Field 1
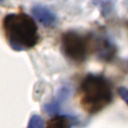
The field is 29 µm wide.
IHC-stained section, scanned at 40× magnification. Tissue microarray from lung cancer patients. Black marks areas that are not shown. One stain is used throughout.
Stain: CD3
Tissue: alveoli
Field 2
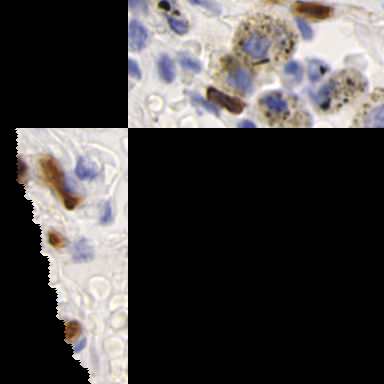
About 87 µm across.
Tissue: alveoli